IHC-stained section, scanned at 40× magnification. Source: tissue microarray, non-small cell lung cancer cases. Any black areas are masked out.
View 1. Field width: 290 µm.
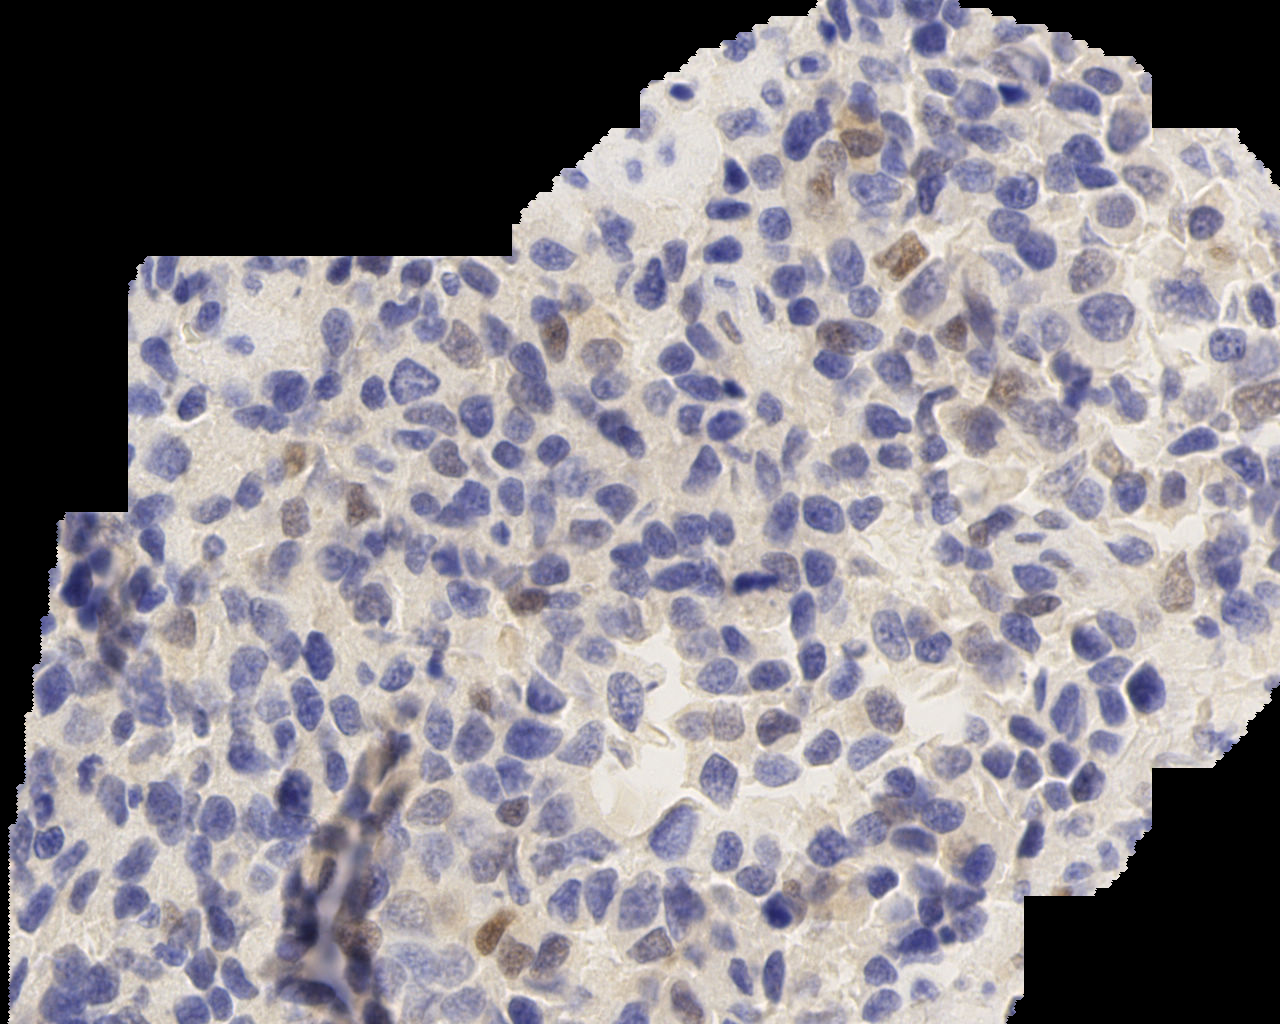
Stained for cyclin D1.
Predominantly tumor tissue.
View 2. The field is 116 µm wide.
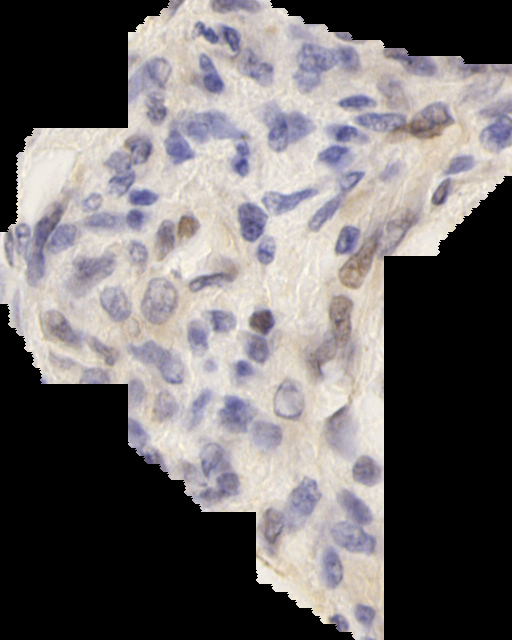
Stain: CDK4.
Predominantly stromal tissue.
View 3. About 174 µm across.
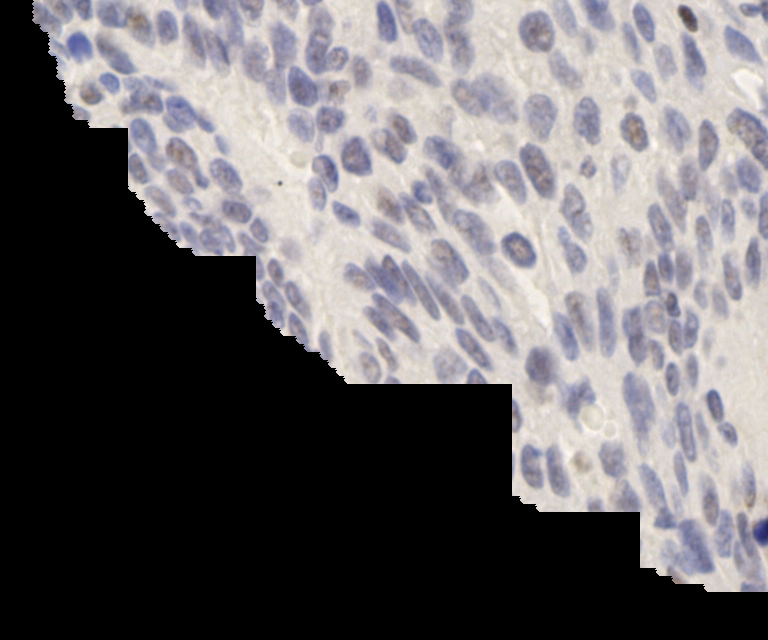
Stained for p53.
Tissue type: tumor tissue.
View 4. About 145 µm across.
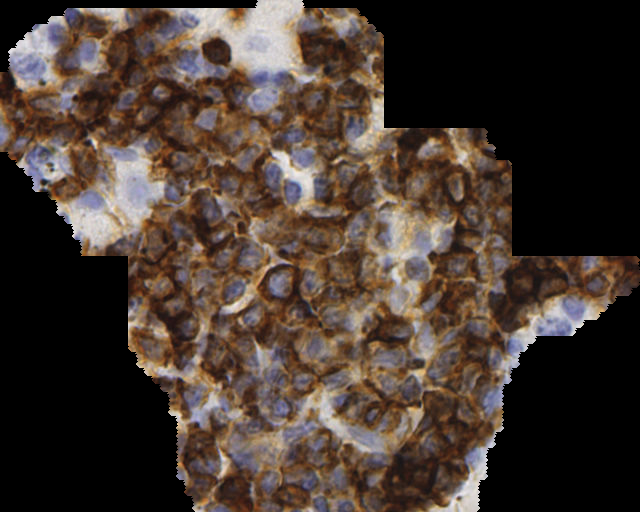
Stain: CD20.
Tissue type: immune cells.